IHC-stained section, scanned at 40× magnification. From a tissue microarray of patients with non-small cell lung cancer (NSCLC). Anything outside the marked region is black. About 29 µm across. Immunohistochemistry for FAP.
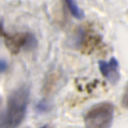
{"tissue": "alveoli"}